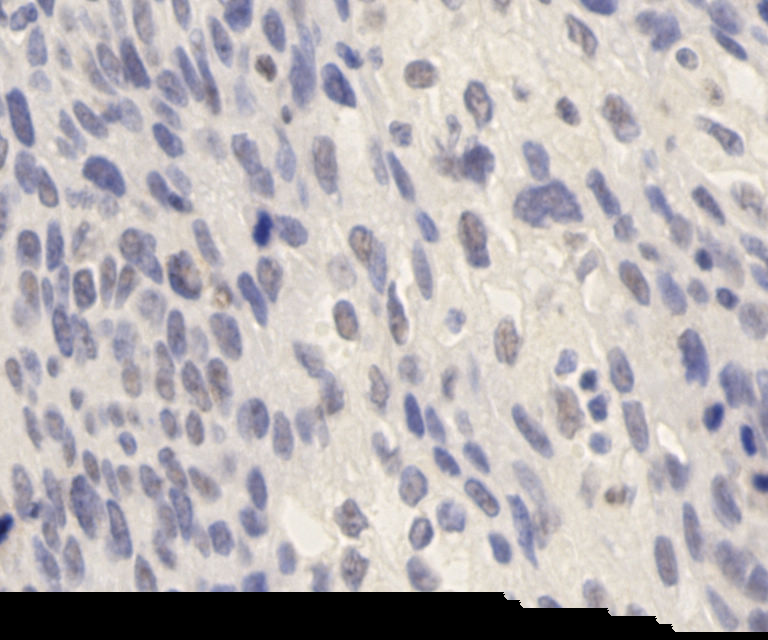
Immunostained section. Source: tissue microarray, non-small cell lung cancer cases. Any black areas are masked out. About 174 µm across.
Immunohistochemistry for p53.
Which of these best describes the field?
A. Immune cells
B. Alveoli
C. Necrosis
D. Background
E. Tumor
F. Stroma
E. Tumor